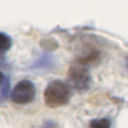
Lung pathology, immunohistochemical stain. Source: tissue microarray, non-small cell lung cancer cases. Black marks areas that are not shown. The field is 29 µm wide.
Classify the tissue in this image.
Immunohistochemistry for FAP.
Alveoli.